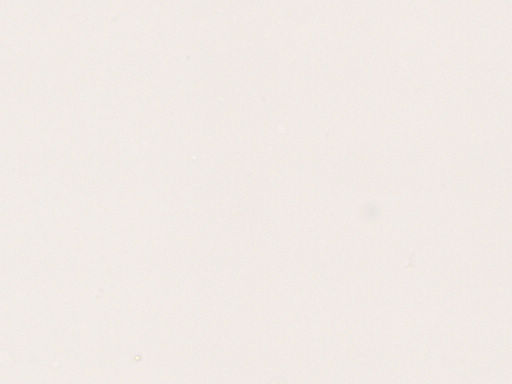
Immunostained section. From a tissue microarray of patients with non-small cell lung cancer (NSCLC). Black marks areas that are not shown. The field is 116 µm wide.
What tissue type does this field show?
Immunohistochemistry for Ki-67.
Background.